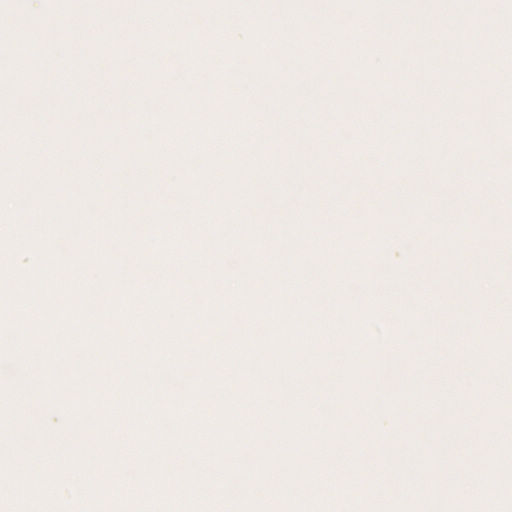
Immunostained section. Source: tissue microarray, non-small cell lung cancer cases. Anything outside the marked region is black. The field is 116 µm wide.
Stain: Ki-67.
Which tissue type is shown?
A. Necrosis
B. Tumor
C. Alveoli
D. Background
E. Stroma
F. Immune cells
D. Background